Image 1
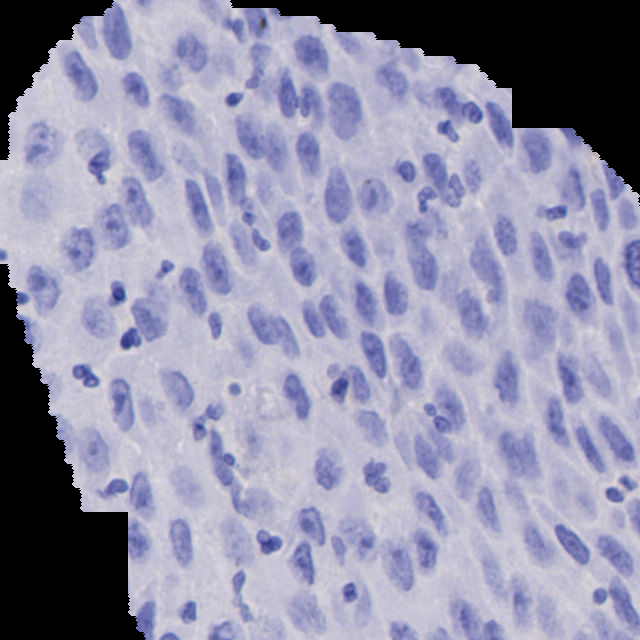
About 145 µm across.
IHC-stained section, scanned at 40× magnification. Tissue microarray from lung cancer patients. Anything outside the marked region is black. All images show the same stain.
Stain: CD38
Tissue: tumor
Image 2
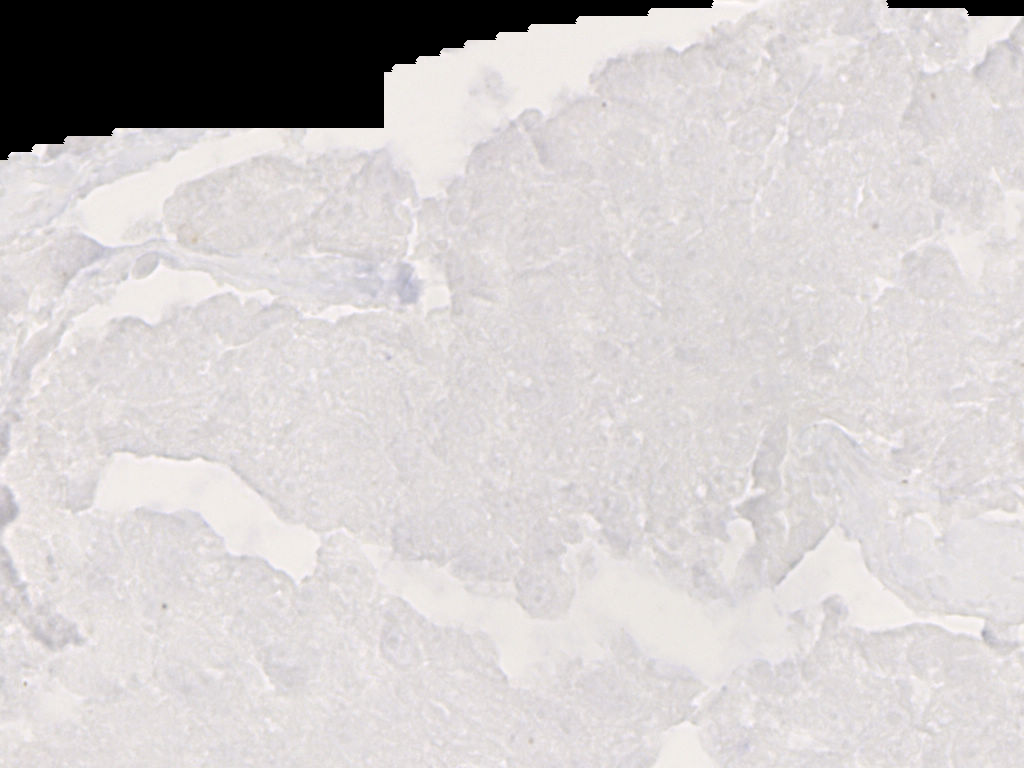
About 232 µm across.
Tissue: necrosis